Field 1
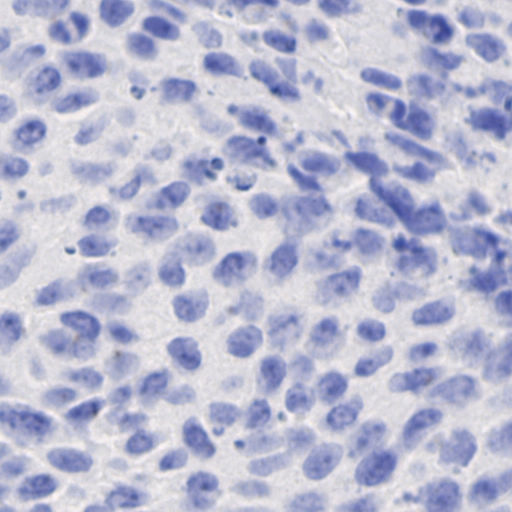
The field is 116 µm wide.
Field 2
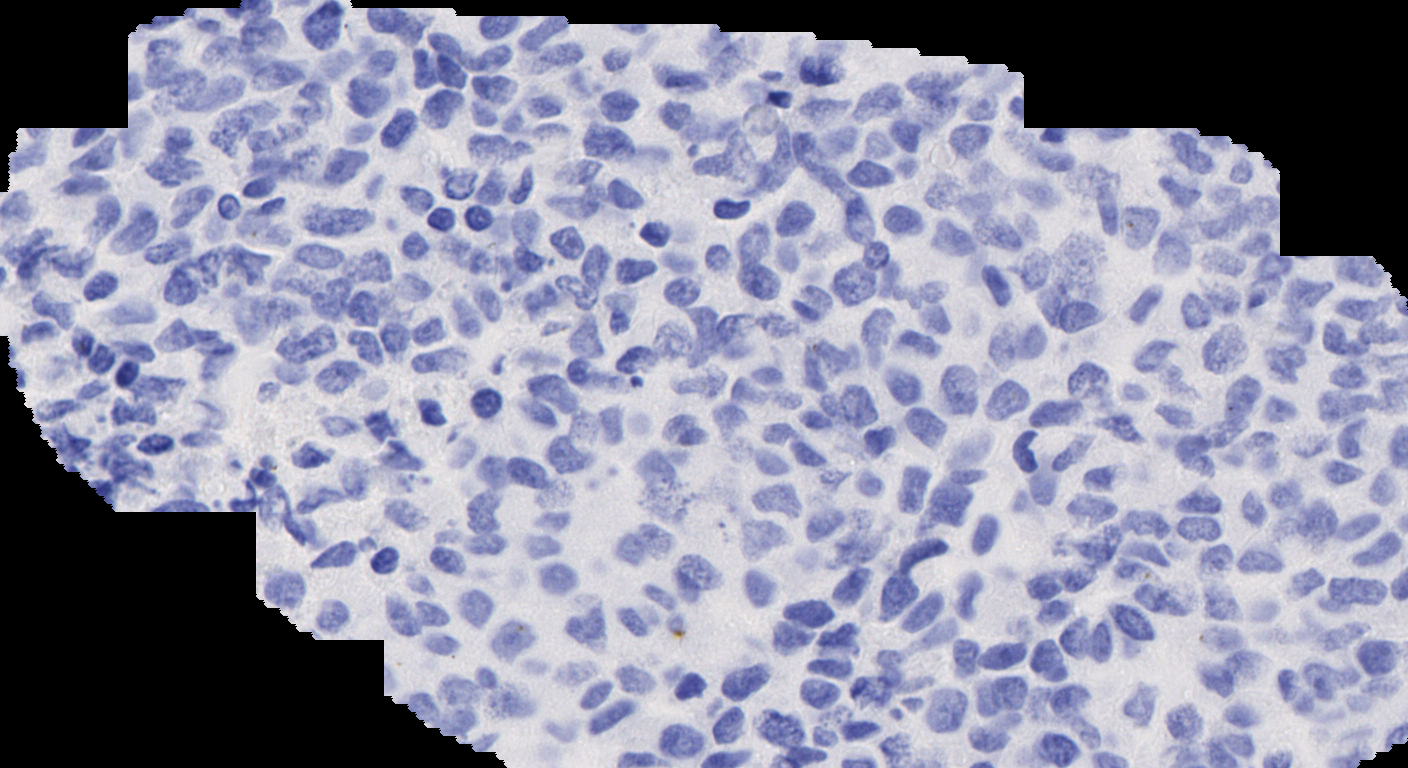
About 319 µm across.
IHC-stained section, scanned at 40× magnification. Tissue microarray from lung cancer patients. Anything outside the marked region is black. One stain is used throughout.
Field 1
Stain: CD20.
{"tissue": "tumor"}
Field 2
{"tissue": "tumor"}